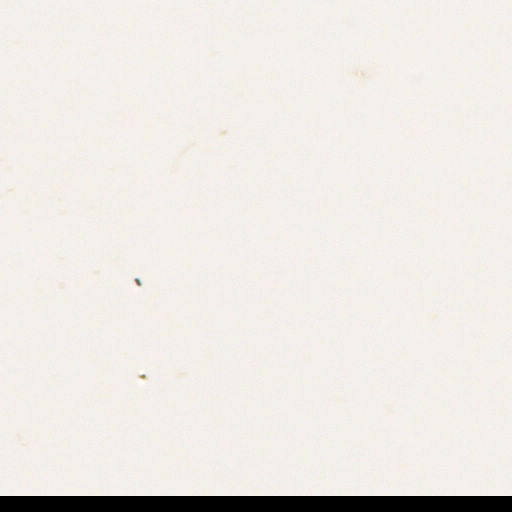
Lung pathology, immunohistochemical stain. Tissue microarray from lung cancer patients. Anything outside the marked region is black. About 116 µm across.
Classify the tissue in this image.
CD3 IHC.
Background.